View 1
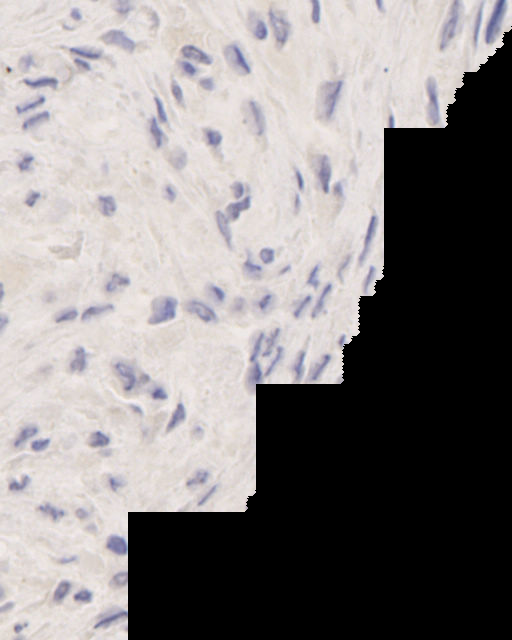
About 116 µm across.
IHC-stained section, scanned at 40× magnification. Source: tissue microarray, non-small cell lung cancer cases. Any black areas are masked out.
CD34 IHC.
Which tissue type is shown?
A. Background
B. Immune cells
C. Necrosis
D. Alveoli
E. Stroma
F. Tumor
E. Stroma
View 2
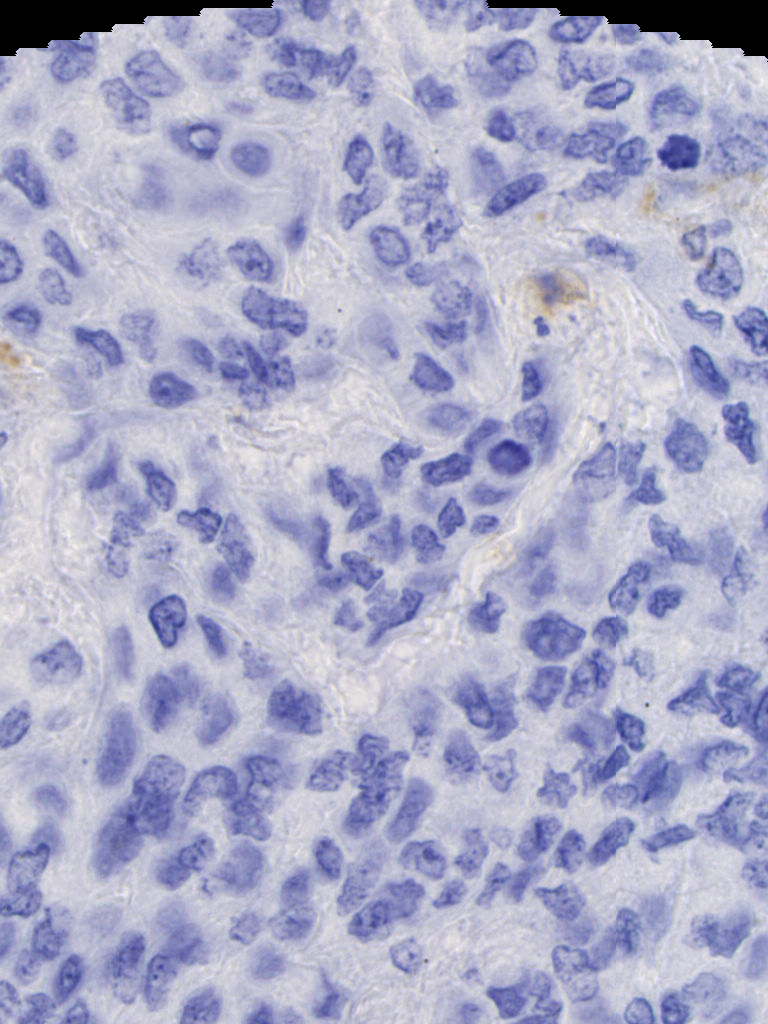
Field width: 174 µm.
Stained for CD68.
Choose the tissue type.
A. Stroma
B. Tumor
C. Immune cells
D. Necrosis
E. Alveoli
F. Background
B. Tumor